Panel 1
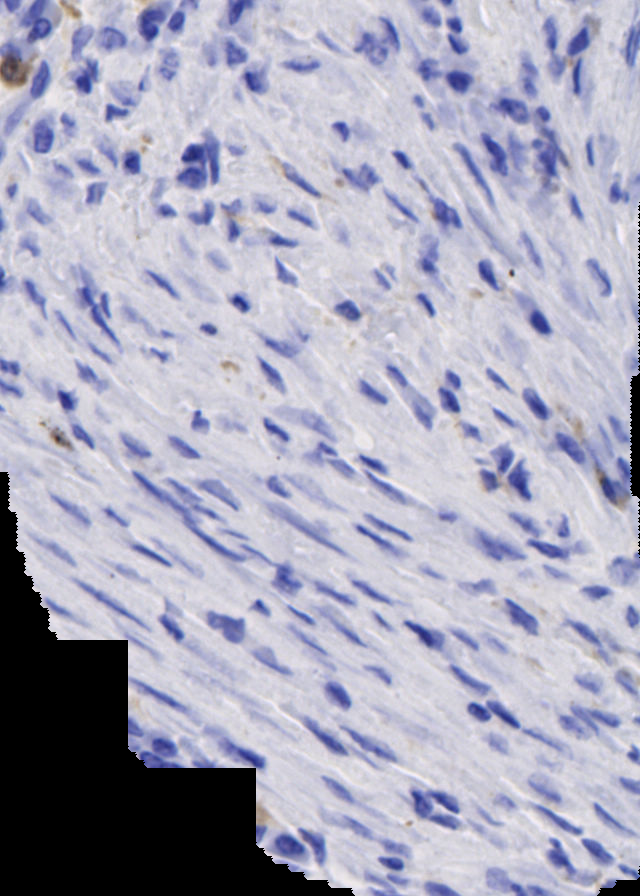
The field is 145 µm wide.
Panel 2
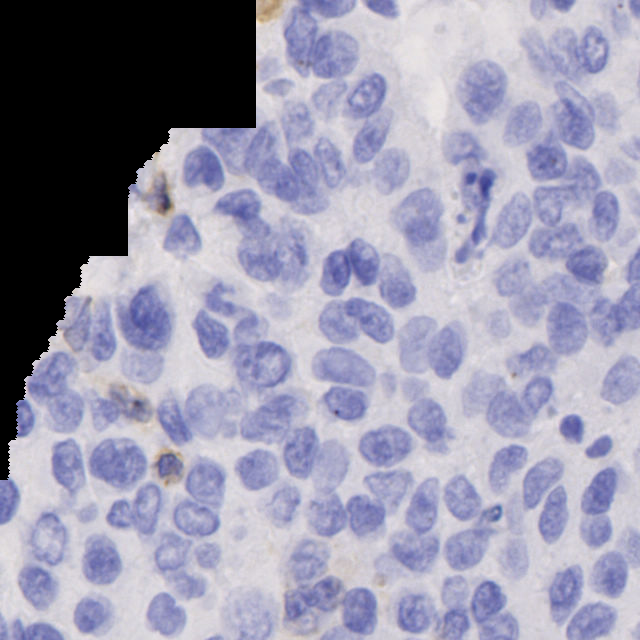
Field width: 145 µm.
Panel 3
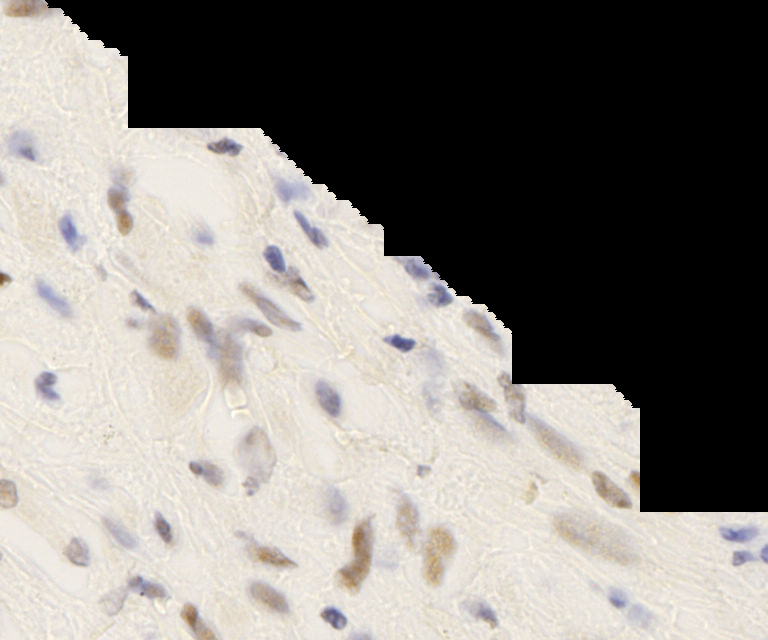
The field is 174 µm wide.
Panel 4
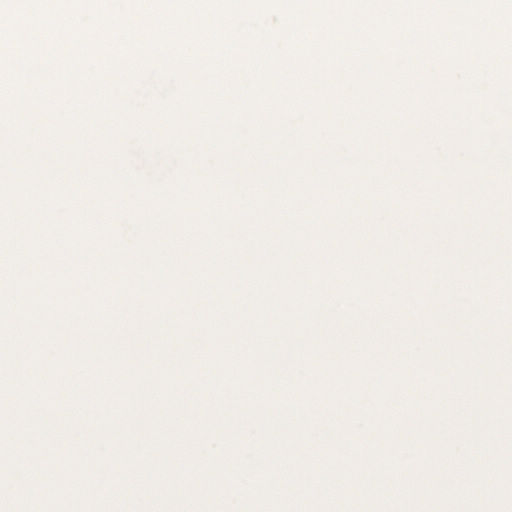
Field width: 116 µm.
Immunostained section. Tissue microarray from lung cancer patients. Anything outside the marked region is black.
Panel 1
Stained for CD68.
Stroma.
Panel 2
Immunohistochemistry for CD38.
Predominantly tumor cells.
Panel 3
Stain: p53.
Tissue type: stroma.
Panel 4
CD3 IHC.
Tissue type: background.